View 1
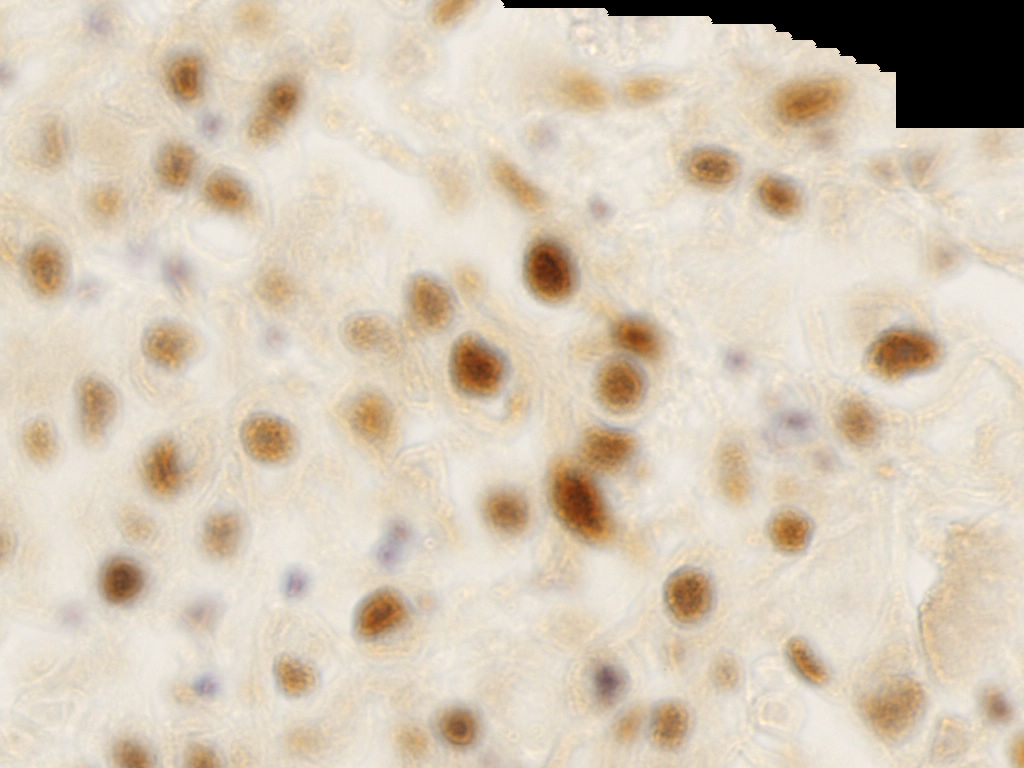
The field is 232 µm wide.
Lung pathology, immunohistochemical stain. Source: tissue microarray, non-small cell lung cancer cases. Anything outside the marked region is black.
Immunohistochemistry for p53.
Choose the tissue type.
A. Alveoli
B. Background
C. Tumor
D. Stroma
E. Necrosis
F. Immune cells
C. Tumor
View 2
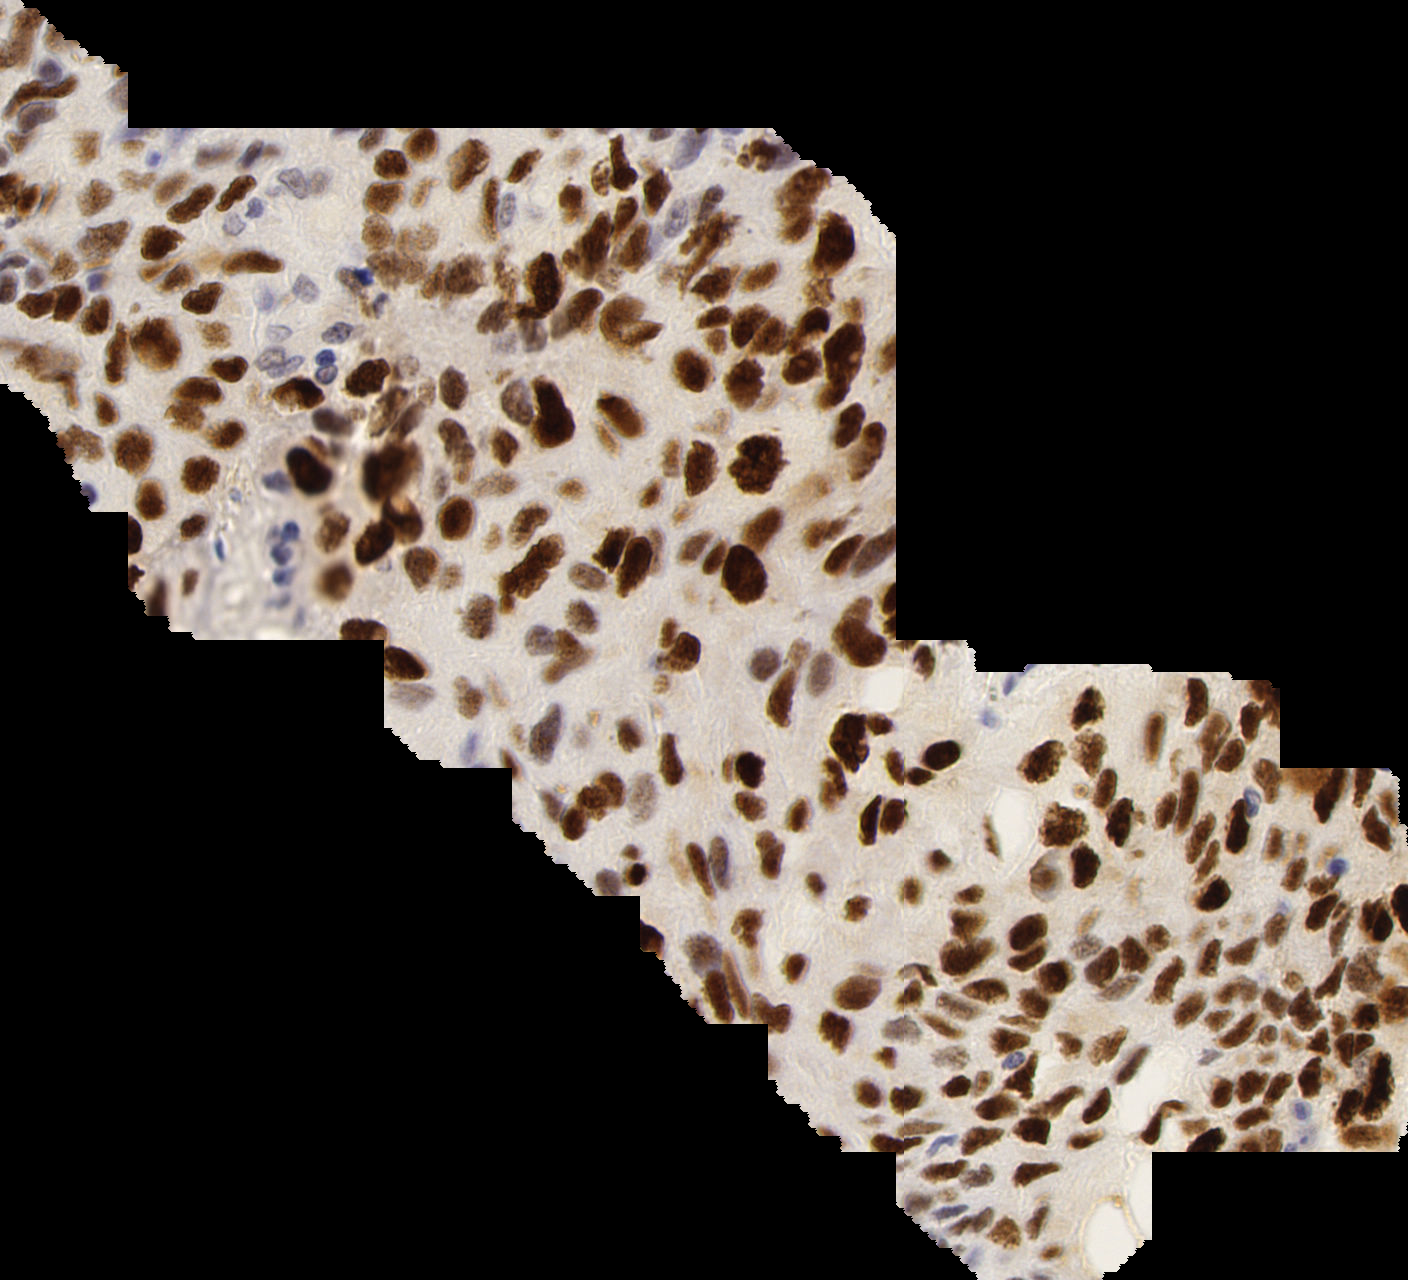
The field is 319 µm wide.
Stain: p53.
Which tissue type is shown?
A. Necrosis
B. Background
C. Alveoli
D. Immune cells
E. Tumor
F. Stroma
E. Tumor